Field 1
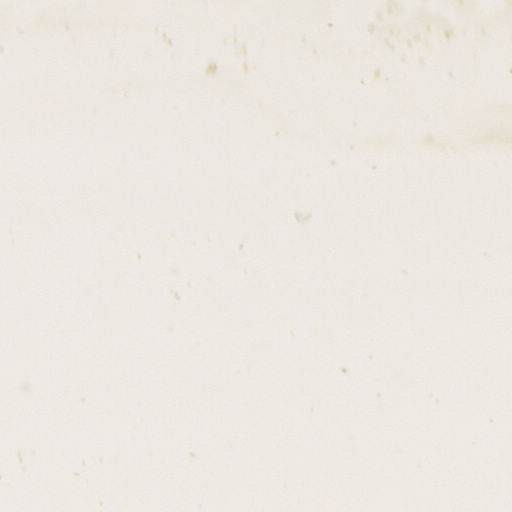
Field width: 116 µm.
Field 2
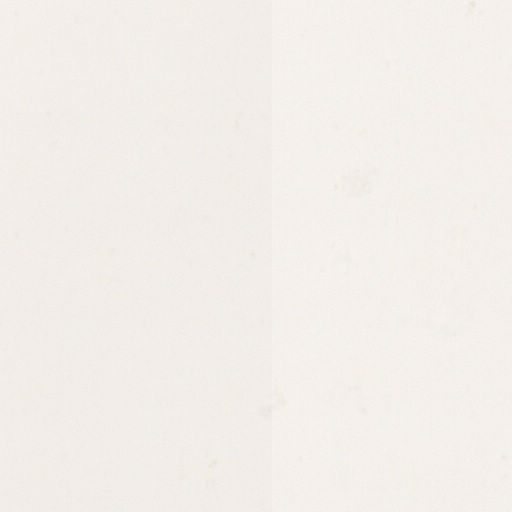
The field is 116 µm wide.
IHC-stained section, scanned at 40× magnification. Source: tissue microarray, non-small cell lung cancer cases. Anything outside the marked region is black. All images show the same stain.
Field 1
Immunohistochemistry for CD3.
Background.
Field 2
Background.